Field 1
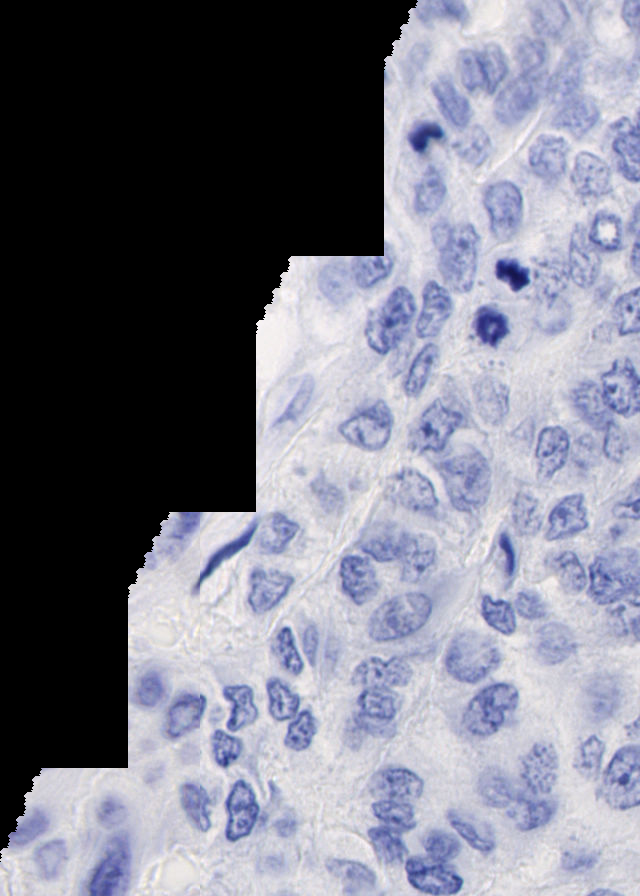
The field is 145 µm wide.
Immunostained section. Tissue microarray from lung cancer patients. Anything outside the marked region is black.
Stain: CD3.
Tissue type: tumor tissue.
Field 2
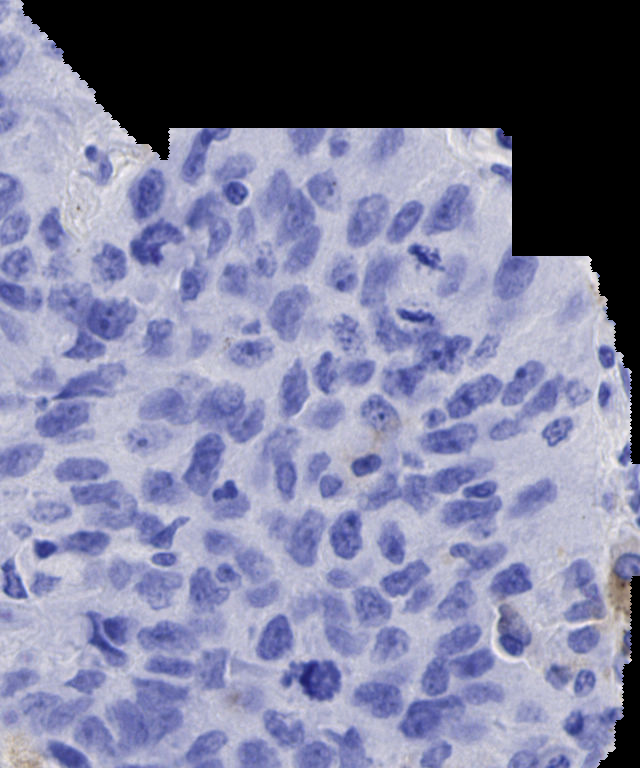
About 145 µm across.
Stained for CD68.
The field consists mainly of tumor tissue.
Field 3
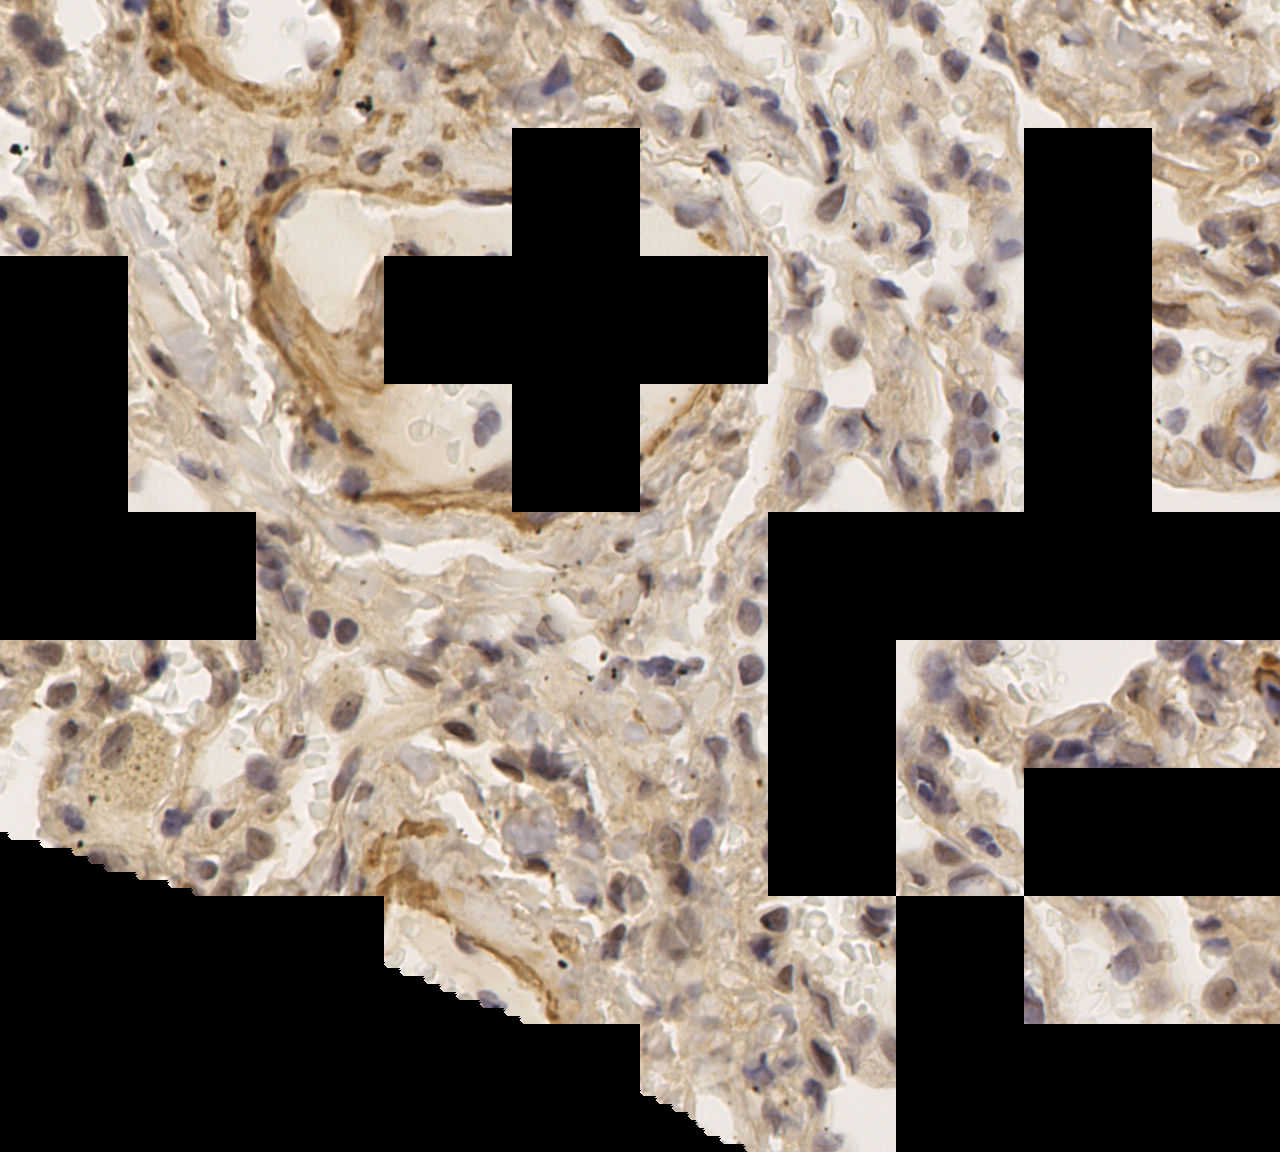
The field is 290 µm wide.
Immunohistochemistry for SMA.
Alveoli.